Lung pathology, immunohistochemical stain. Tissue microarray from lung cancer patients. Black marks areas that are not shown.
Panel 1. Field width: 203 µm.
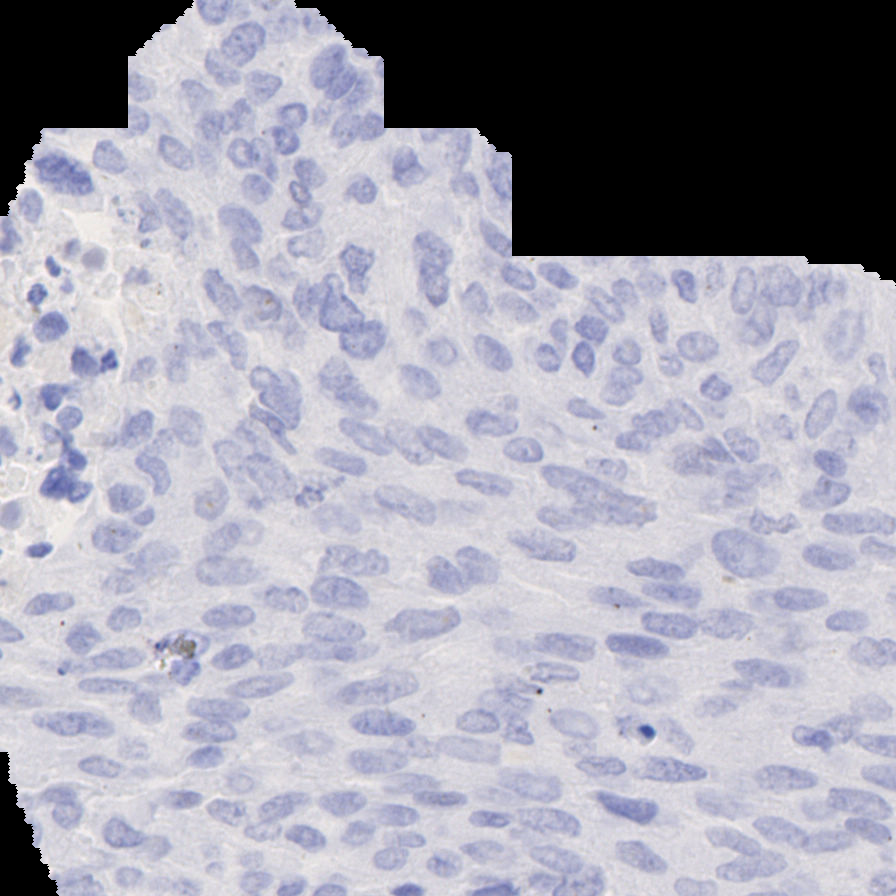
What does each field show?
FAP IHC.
Tumor.
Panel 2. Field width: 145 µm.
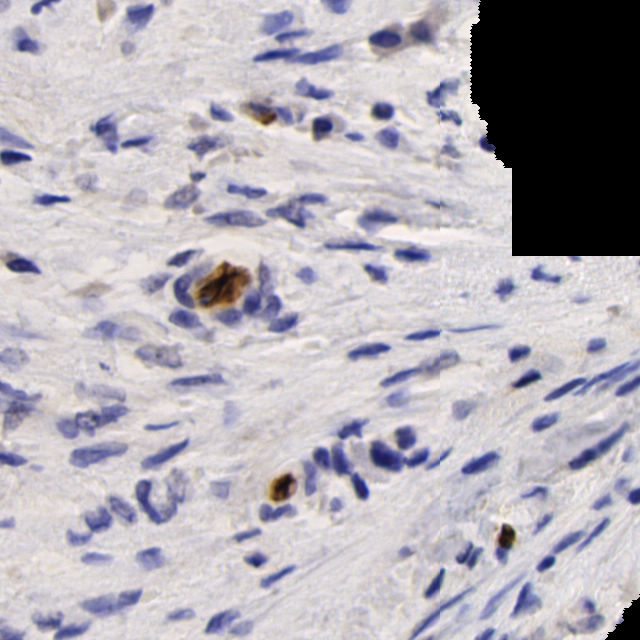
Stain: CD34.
Stromal tissue.